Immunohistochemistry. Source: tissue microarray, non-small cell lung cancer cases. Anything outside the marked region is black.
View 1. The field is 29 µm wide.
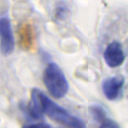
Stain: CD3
Tissue: alveoli
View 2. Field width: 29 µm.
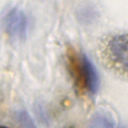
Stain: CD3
Tissue: alveoli
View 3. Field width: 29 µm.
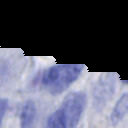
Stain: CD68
Tissue: tumor
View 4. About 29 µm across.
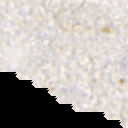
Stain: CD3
Tissue: necrosis